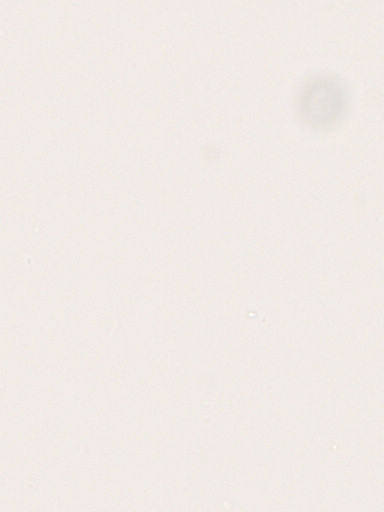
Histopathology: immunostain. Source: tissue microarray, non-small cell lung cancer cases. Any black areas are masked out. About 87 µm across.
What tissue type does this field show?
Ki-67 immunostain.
Background.